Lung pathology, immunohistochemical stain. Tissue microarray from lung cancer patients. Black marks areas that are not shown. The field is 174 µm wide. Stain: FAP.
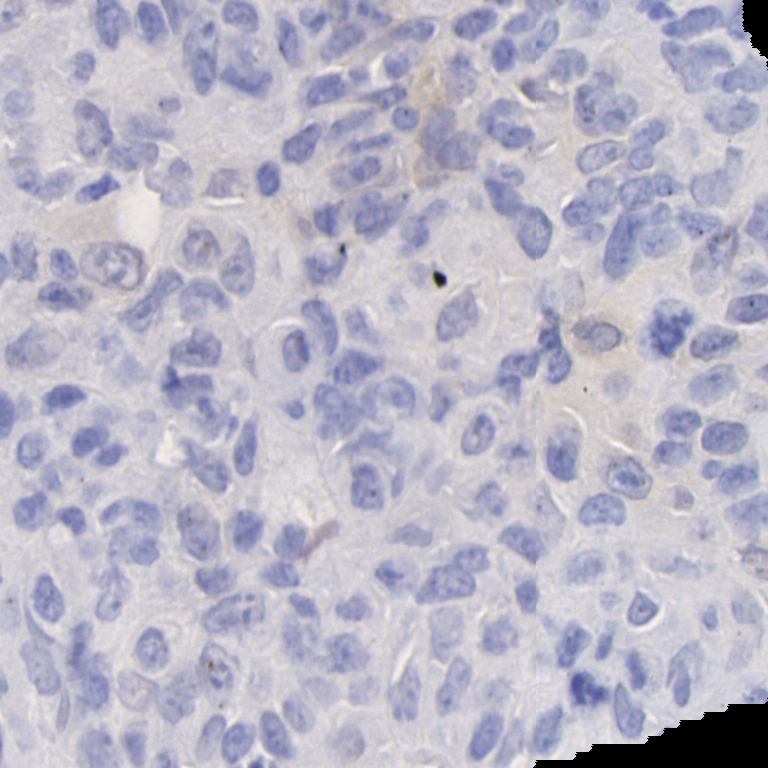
Tissue type: tumor.